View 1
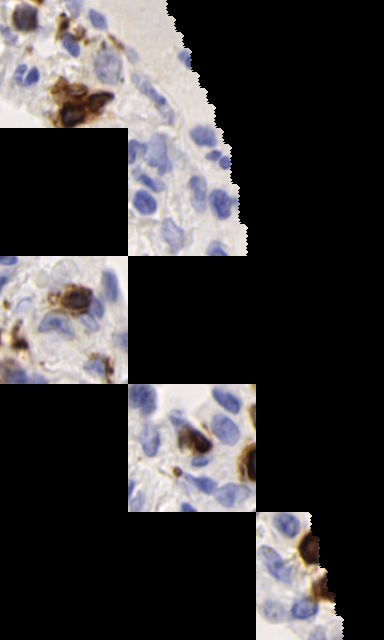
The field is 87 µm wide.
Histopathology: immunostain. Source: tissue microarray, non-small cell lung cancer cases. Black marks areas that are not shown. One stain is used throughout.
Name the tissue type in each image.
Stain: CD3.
Alveolar tissue.
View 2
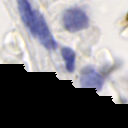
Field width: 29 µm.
Alveolar tissue.
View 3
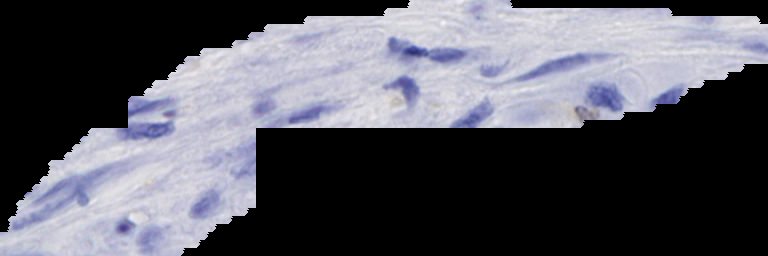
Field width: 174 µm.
Stromal tissue.